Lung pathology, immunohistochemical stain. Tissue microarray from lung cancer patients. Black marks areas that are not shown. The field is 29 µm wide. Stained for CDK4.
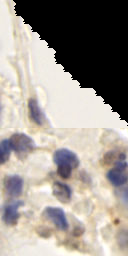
Tissue type: alveolar tissue.